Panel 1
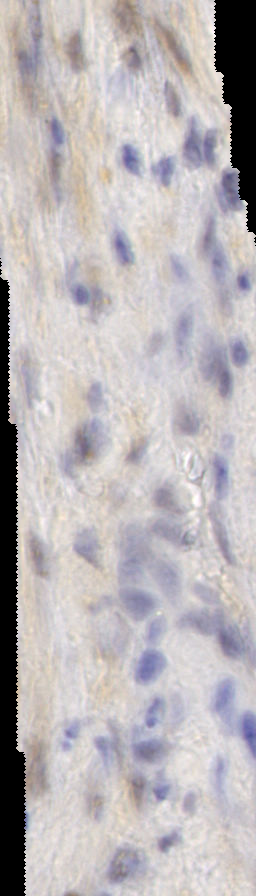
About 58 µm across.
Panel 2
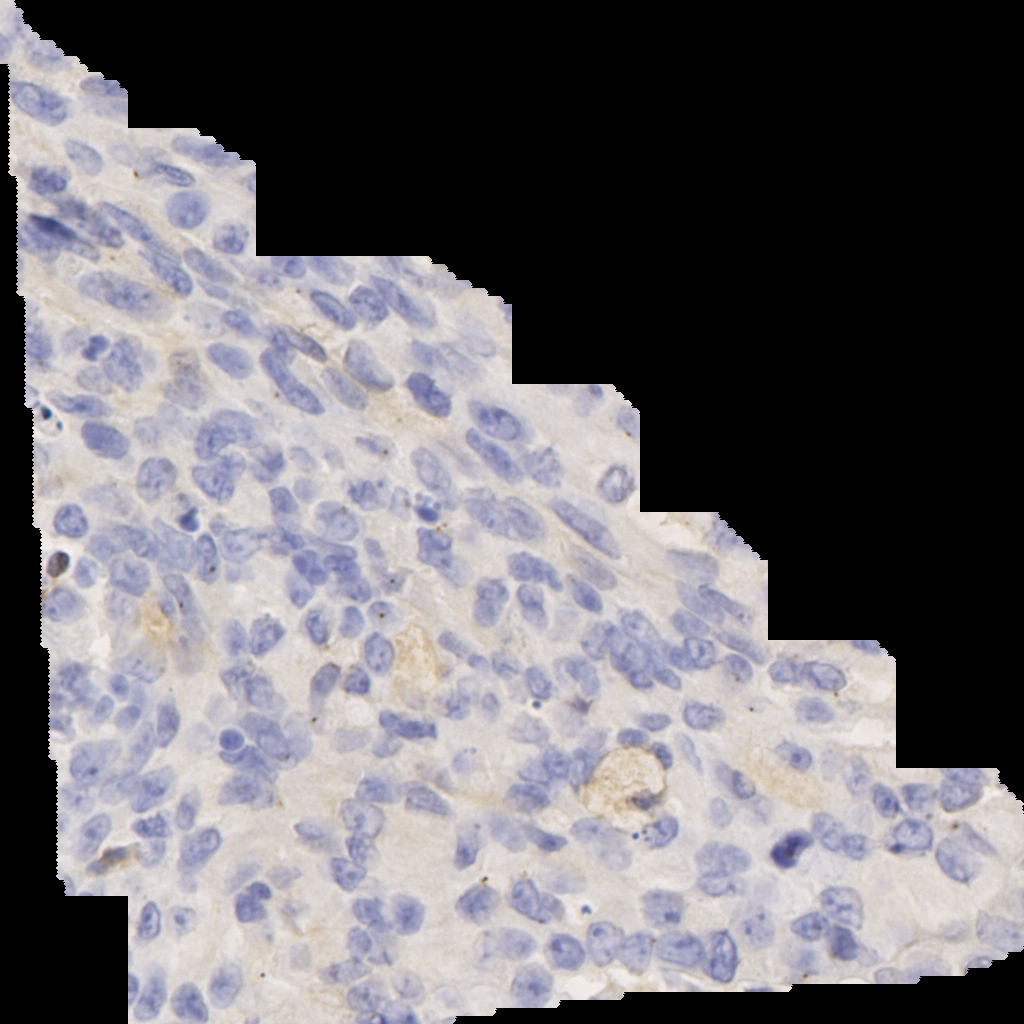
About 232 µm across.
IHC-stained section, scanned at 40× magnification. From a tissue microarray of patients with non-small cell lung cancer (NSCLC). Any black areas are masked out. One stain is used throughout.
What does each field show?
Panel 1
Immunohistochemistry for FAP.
Stromal tissue.
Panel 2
Tumor.